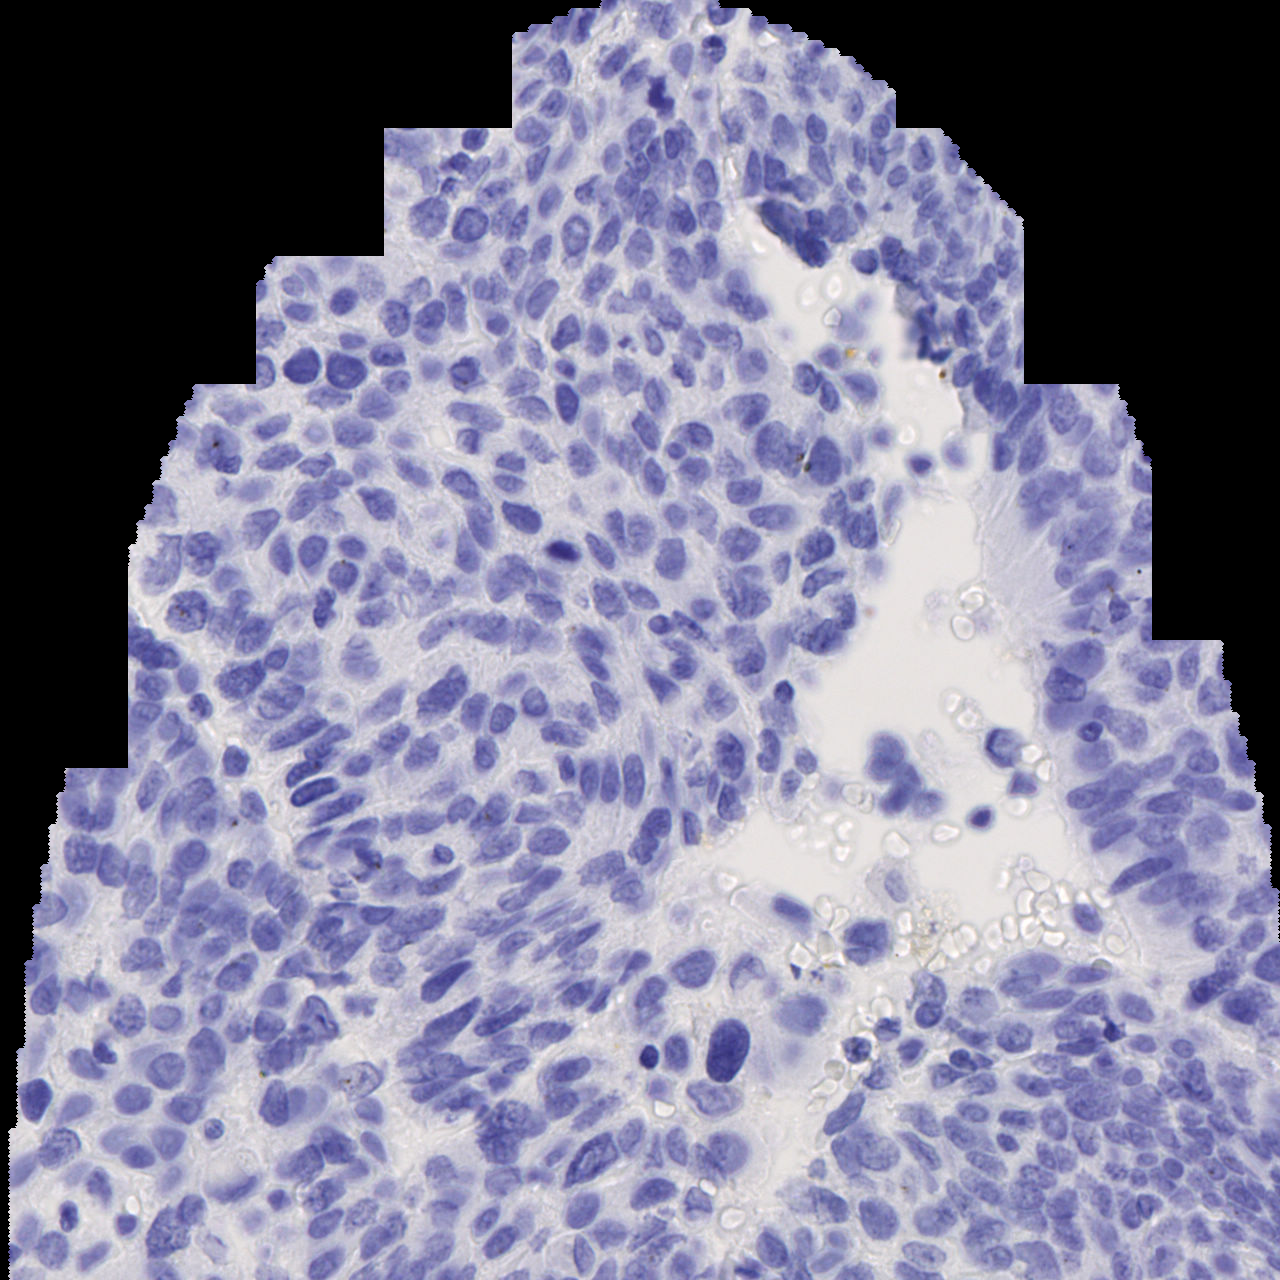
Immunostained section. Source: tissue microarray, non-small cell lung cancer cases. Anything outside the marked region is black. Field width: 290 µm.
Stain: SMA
Tissue: tumor